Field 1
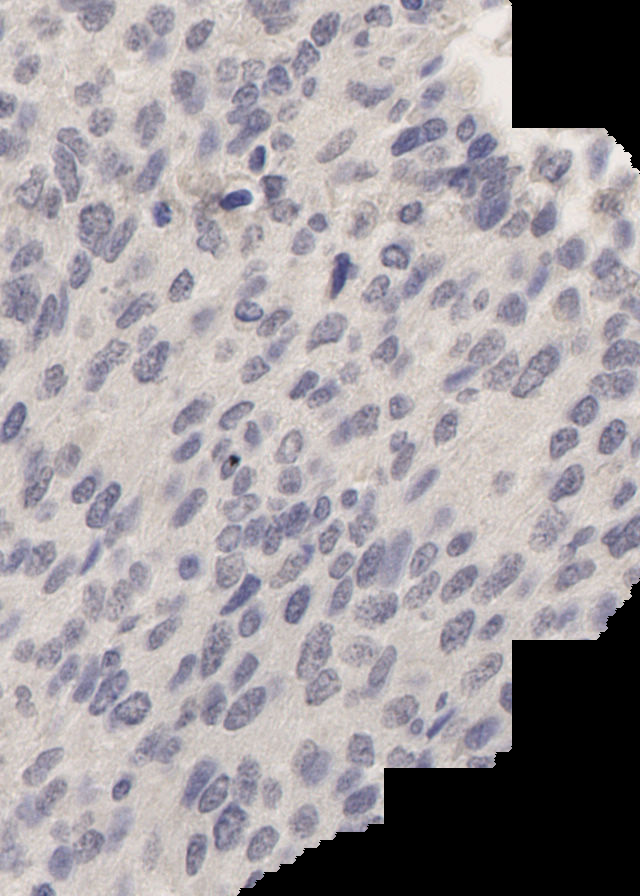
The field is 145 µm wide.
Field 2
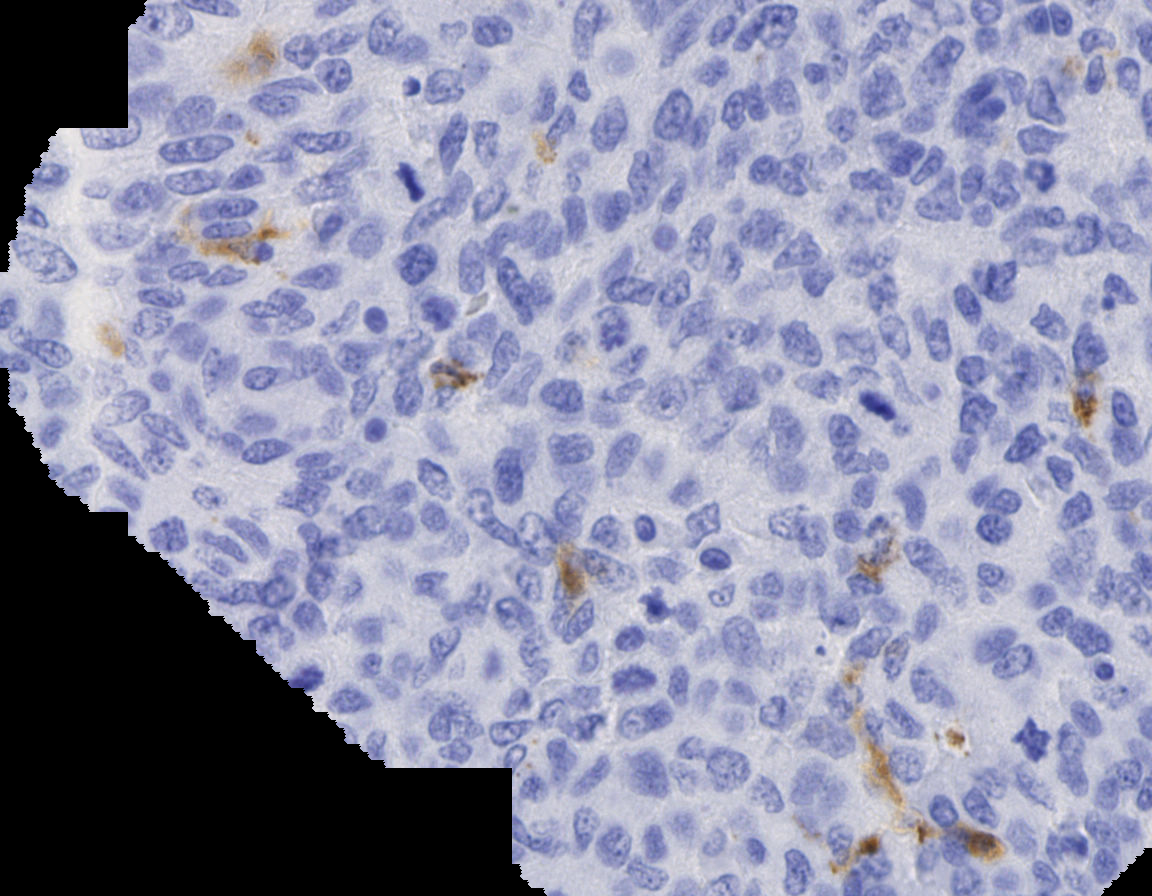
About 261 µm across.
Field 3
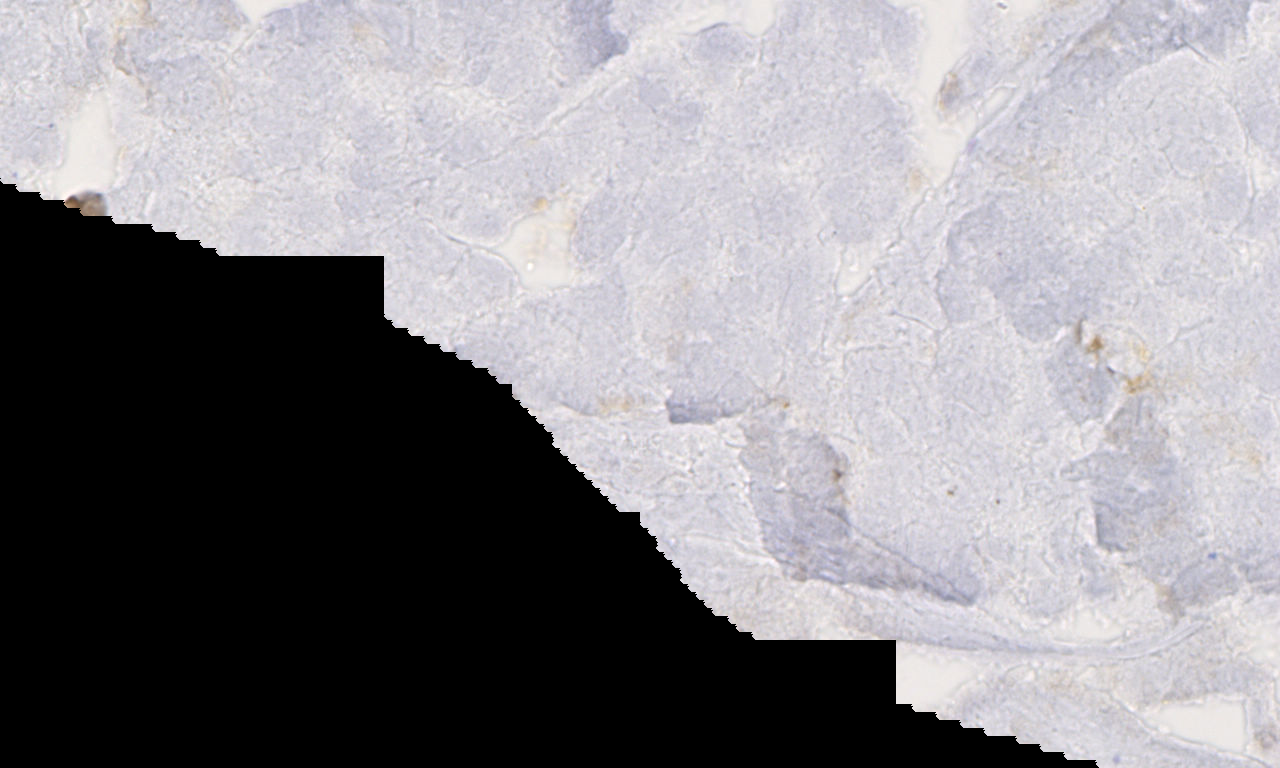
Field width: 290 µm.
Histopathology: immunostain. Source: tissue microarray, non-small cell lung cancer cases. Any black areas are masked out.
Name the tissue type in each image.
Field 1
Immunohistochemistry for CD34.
Tumor cells.
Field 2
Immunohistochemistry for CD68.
Tumor cells.
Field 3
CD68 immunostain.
Necrotic tissue.